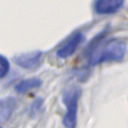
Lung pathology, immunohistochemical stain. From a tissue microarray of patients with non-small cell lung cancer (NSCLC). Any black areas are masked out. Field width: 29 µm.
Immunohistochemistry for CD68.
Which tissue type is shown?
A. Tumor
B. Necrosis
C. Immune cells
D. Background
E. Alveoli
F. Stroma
E. Alveoli